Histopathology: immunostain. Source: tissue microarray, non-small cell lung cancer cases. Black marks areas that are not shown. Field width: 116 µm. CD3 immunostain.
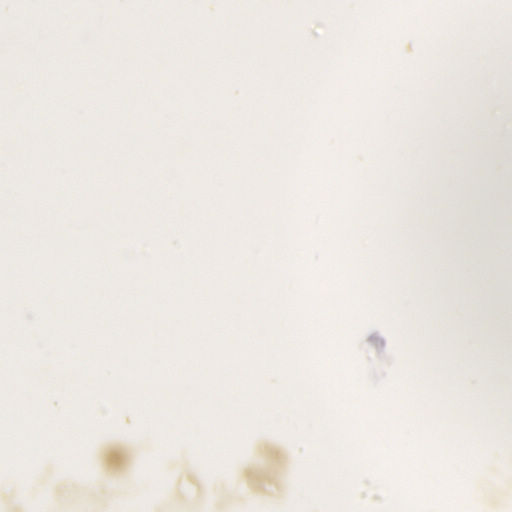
Tissue type: background.